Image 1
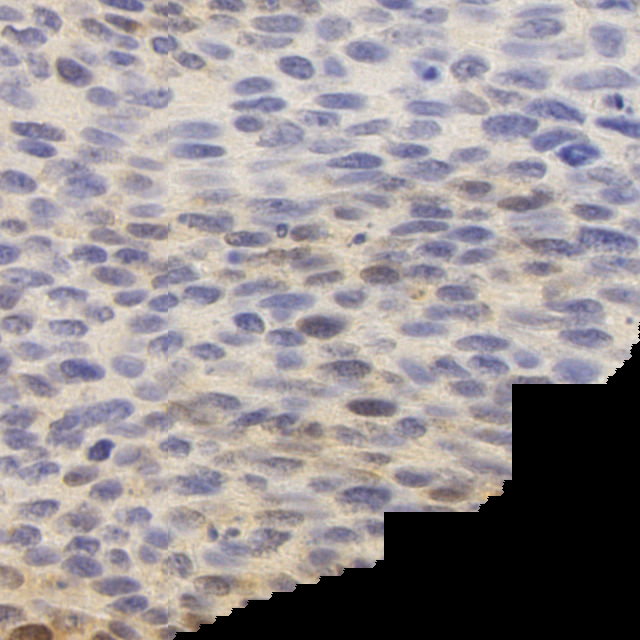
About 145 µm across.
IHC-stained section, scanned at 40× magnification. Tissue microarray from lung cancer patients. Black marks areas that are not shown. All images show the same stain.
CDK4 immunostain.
Tumor tissue.
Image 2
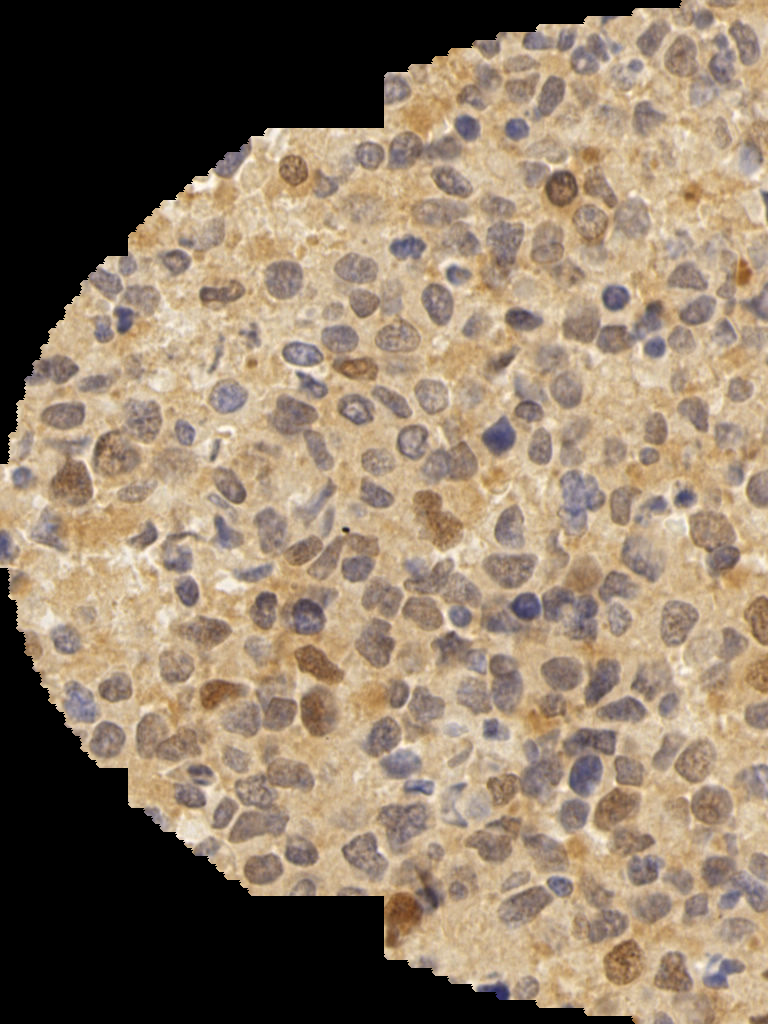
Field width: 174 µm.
The field consists mainly of tumor tissue.
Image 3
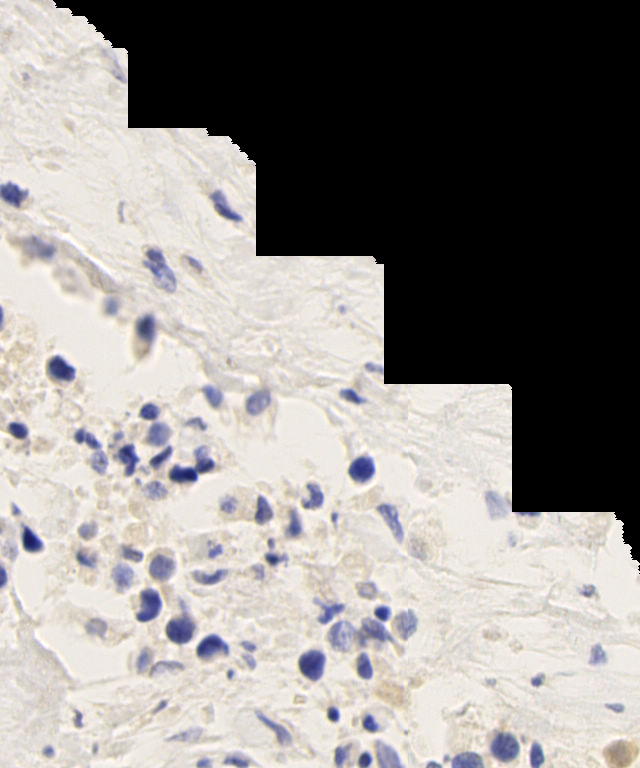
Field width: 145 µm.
The field consists mainly of stromal tissue.